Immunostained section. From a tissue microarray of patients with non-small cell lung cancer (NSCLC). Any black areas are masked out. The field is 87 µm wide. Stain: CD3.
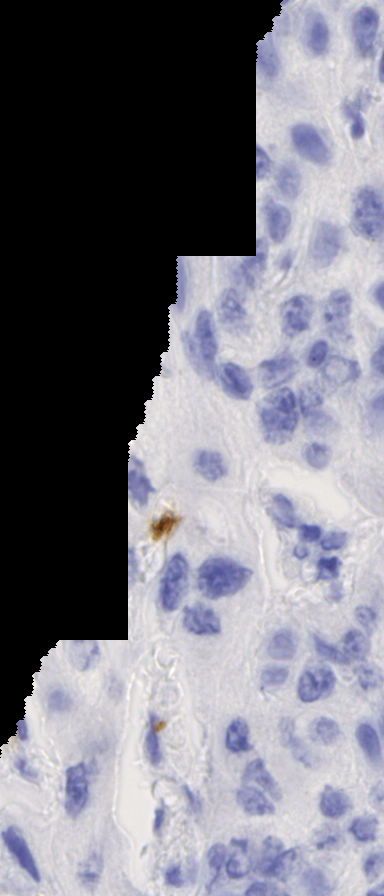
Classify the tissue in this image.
Tumor.